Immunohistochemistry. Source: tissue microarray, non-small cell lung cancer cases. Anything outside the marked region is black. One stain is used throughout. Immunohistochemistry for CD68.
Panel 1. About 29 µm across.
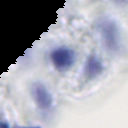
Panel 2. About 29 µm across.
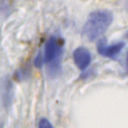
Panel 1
The region was marked as alveolar tissue.
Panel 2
Tissue type: alveolar tissue.